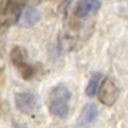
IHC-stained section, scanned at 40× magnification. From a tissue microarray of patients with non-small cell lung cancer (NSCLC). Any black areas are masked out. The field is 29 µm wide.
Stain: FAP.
The field consists mainly of alveolar tissue.